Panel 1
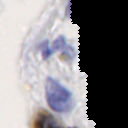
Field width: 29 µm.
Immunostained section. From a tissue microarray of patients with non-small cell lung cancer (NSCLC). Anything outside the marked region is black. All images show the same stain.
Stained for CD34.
The region was marked as alveolar tissue.
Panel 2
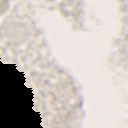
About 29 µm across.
Tumor tissue.
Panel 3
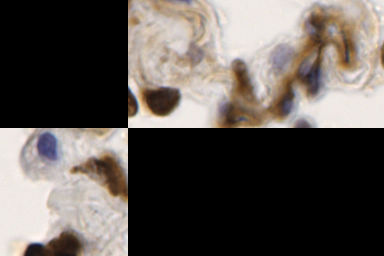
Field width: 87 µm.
This field shows alveolar tissue.
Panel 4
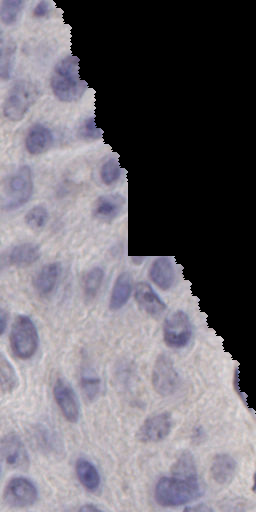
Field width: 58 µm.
The field consists mainly of tumor tissue.